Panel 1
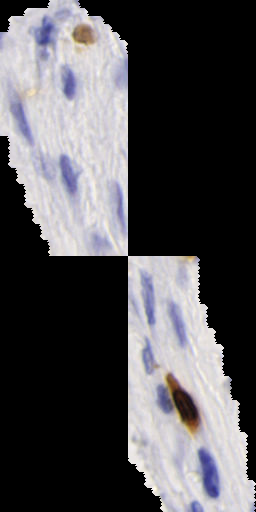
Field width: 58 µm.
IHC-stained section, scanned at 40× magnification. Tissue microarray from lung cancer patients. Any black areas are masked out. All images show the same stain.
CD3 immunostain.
The region was marked as stromal tissue.
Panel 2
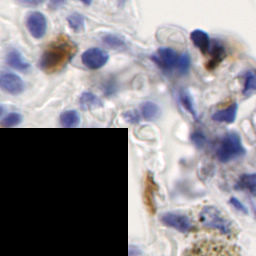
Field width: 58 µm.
Tissue type: alveolar tissue.